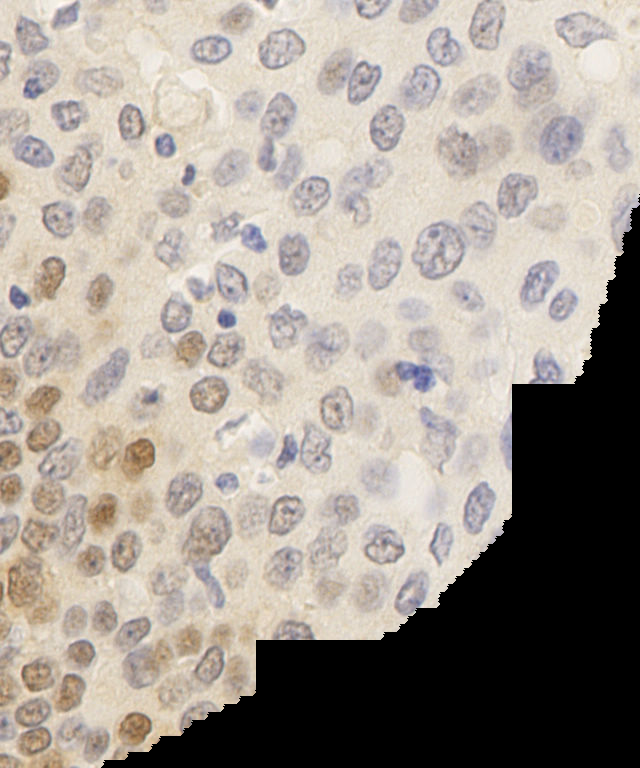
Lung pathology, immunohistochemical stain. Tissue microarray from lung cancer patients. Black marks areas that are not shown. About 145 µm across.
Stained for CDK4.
{"tissue": "tumor"}